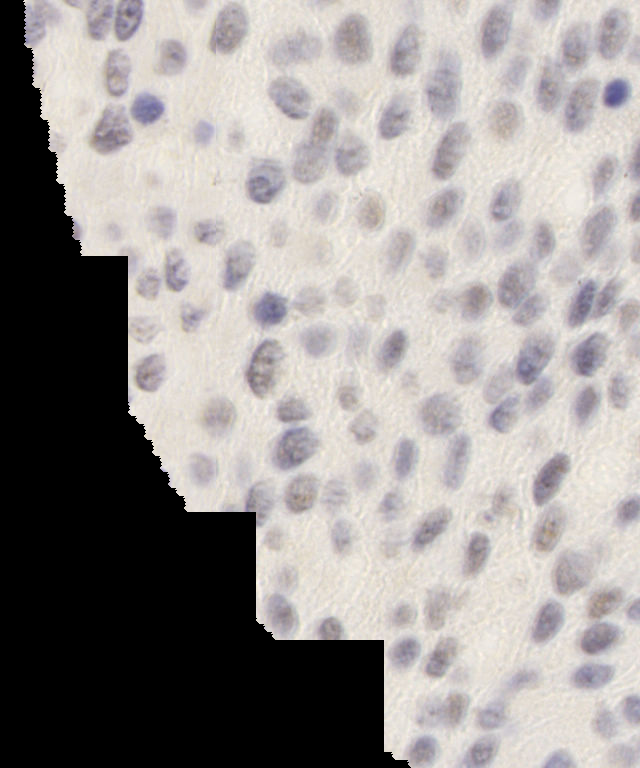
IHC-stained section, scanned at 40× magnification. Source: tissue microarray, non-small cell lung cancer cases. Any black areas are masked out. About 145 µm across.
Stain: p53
Tissue: tumor